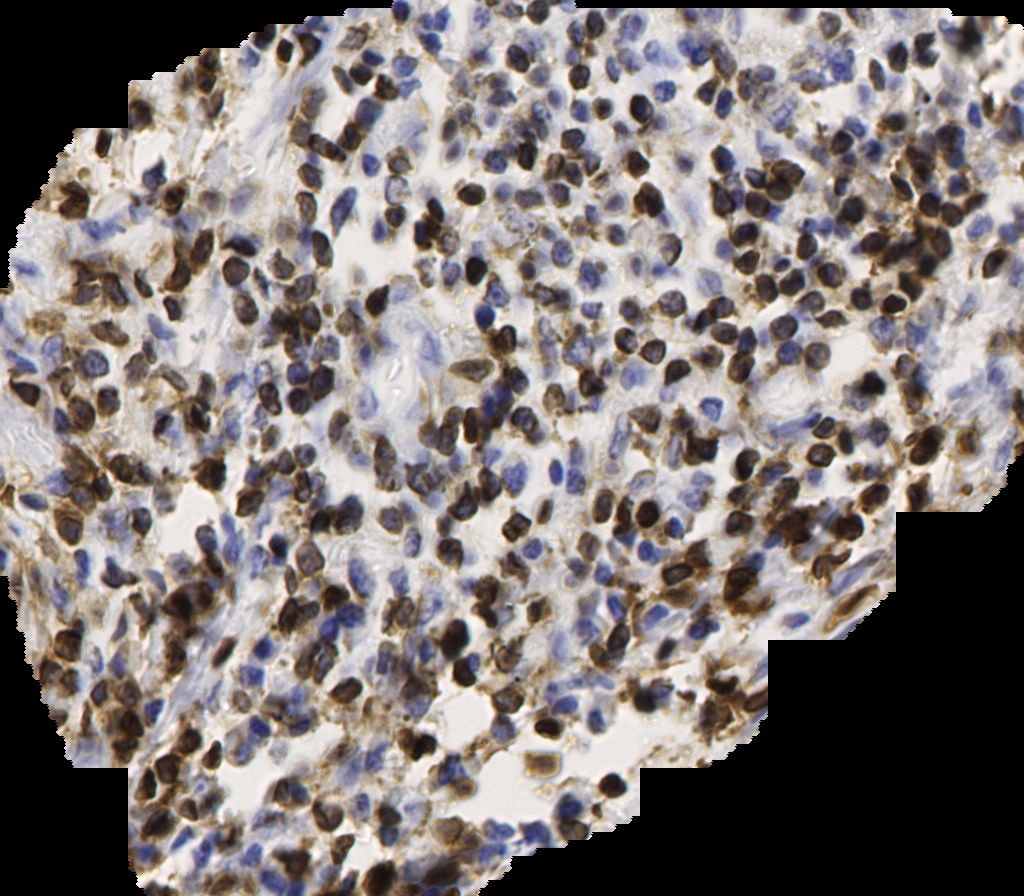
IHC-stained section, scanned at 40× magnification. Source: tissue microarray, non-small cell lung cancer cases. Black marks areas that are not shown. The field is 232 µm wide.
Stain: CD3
Tissue: immune cells